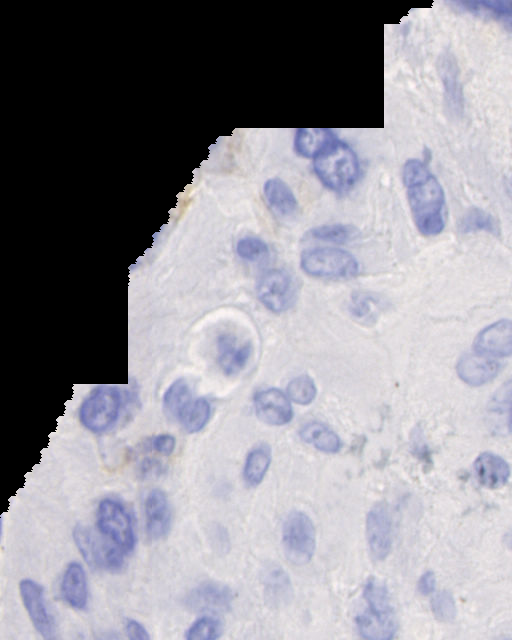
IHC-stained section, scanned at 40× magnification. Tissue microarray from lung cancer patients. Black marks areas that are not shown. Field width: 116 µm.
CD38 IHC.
This field shows tumor.